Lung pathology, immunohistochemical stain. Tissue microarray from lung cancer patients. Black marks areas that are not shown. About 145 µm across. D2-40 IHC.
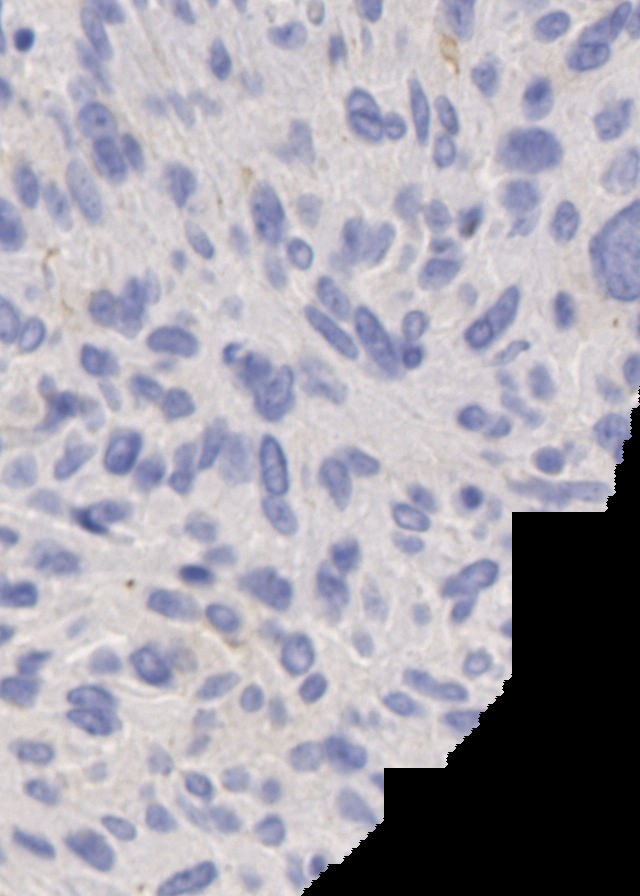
{"tissue": "tumor"}